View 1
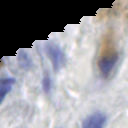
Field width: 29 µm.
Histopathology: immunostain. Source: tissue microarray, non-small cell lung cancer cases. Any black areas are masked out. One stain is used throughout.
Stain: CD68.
The field consists mainly of alveolar tissue.
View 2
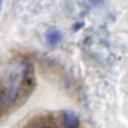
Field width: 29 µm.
Predominantly alveolar tissue.
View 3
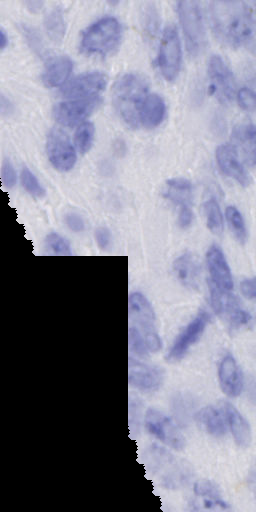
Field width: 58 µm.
Tumor cells.